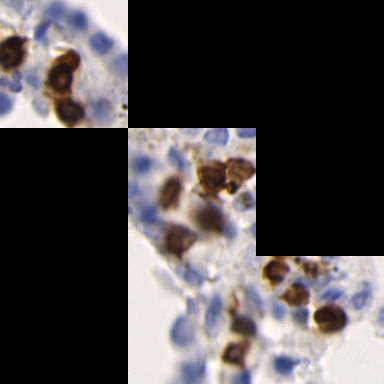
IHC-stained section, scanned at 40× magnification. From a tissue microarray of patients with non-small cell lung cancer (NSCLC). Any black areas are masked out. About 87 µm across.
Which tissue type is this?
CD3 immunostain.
Alveolar tissue.